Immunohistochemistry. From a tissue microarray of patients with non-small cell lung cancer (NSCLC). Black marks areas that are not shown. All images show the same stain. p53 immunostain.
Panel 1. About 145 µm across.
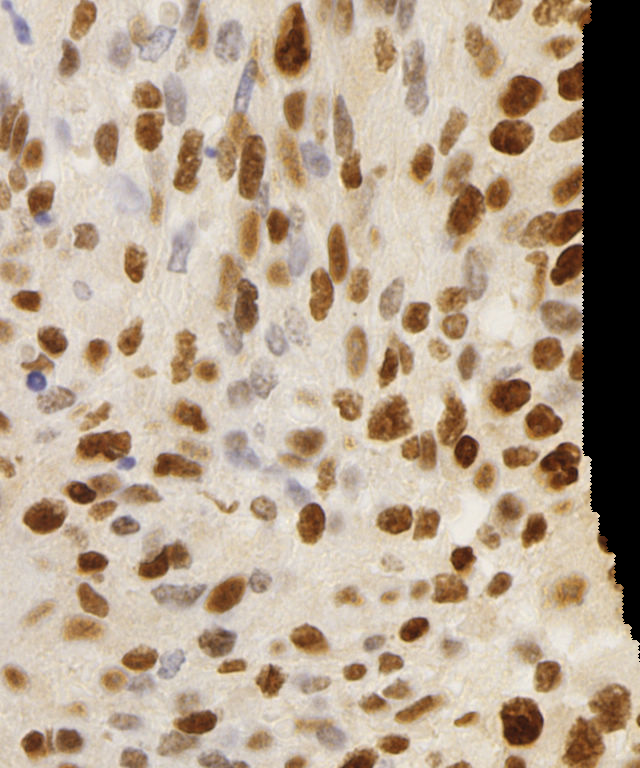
{"tissue": "tumor"}
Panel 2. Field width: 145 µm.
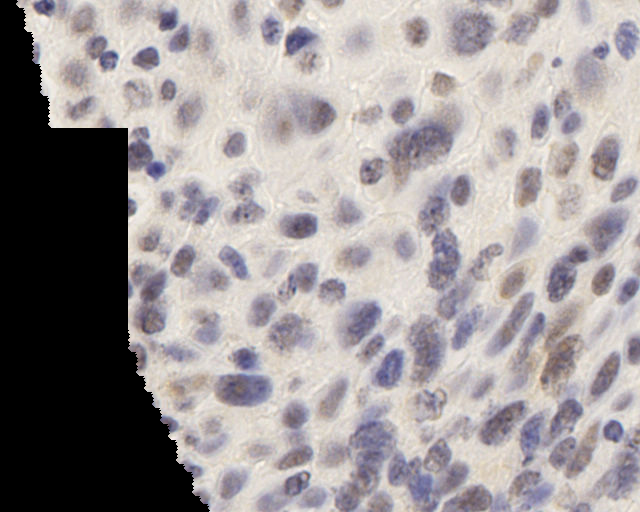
{"tissue": "tumor"}